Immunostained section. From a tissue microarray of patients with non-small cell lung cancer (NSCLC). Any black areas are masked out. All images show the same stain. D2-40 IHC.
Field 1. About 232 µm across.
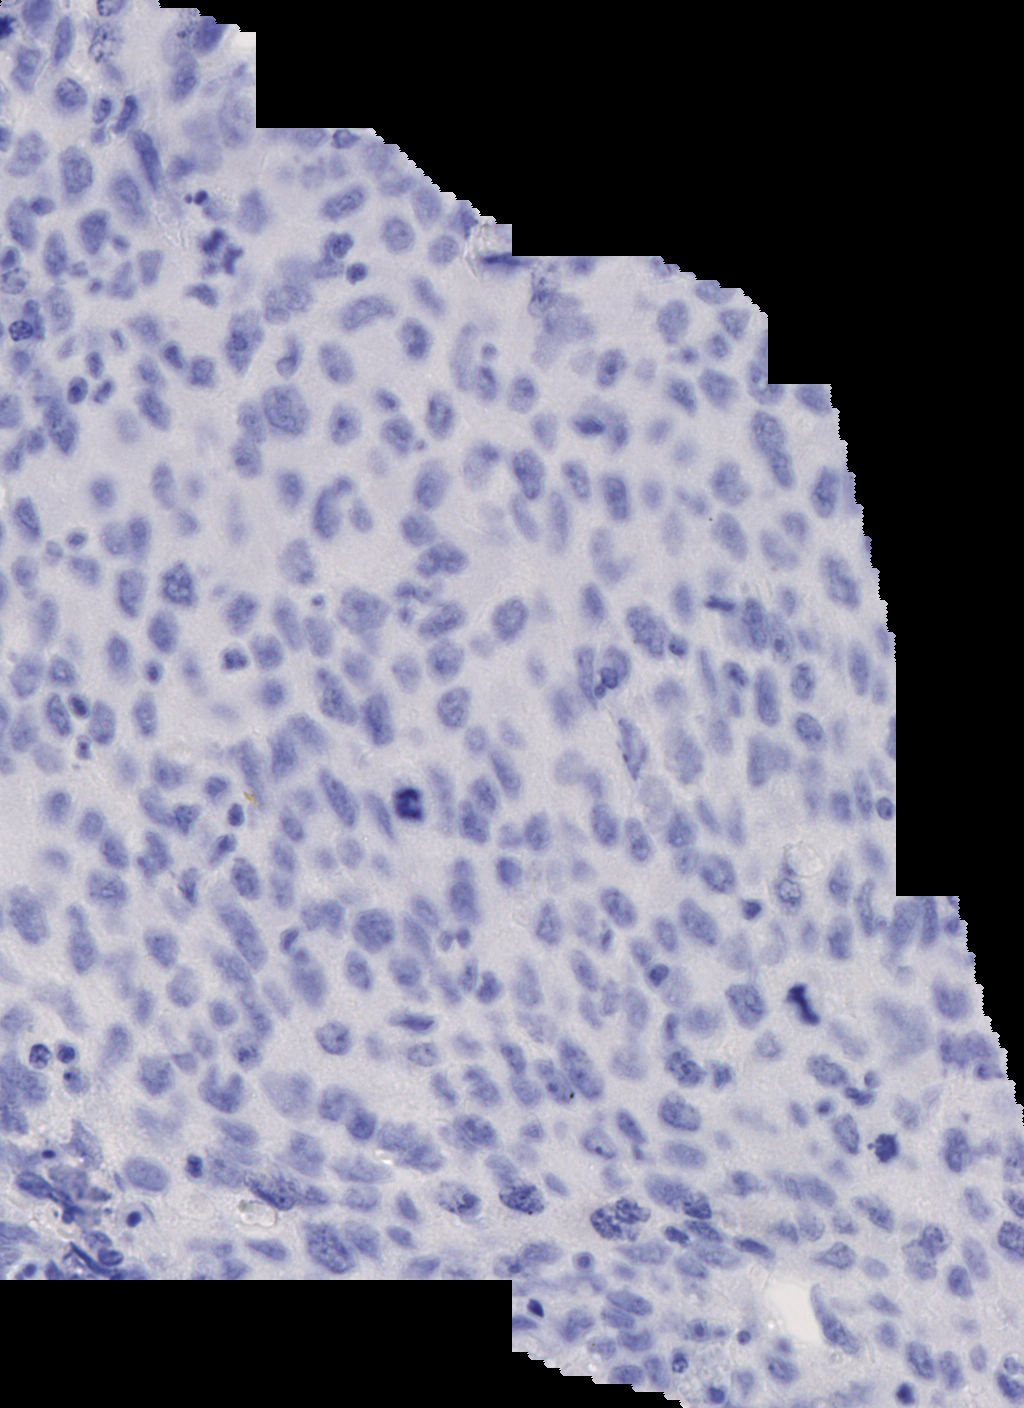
{"tissue": "tumor"}
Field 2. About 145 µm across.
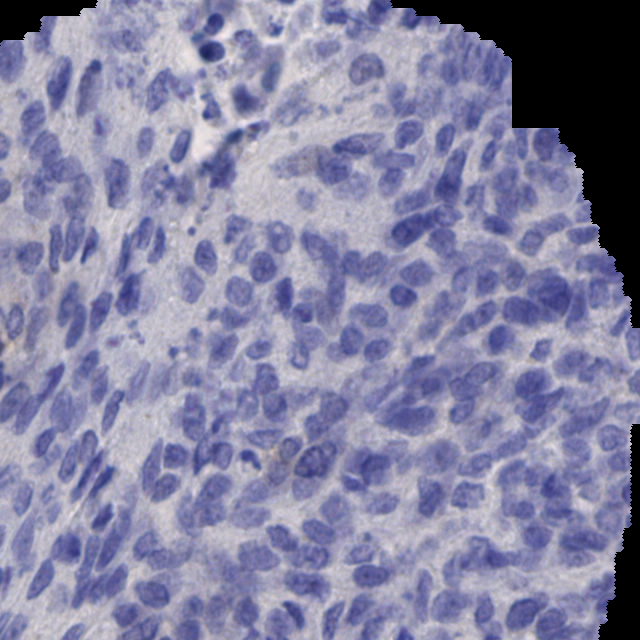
{"tissue": "tumor"}